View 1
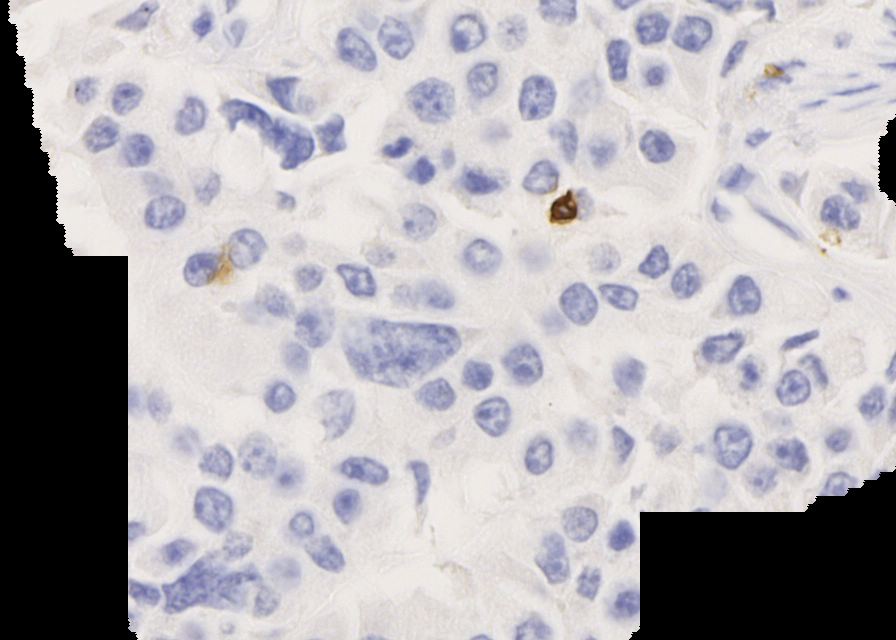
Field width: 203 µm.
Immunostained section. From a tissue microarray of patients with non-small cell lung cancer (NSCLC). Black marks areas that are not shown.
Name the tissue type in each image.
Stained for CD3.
Tumor tissue.
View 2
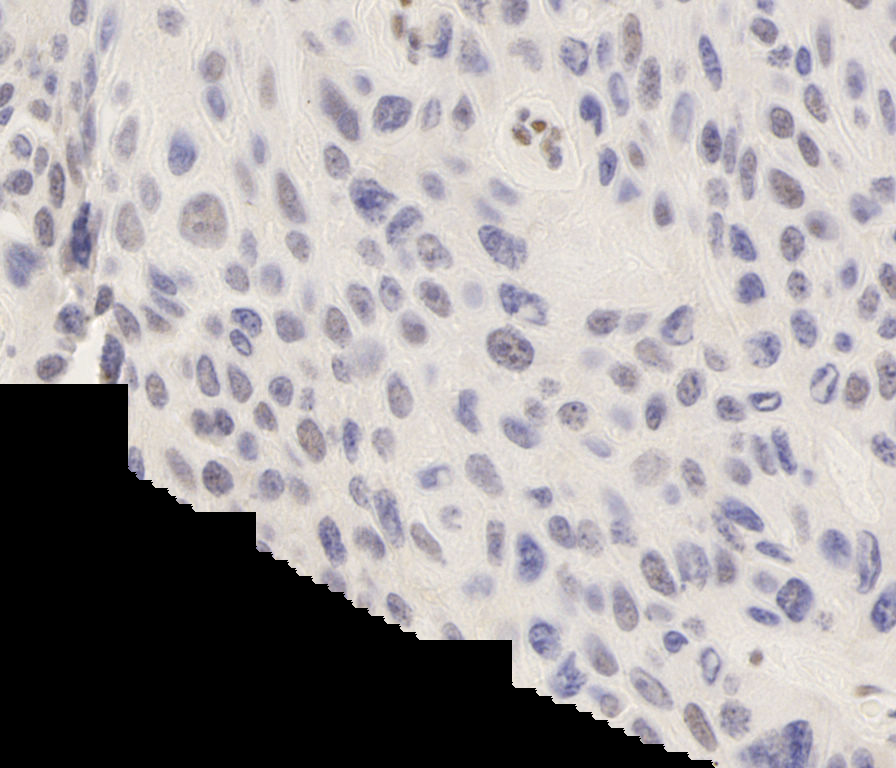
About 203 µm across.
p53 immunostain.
Tumor tissue.